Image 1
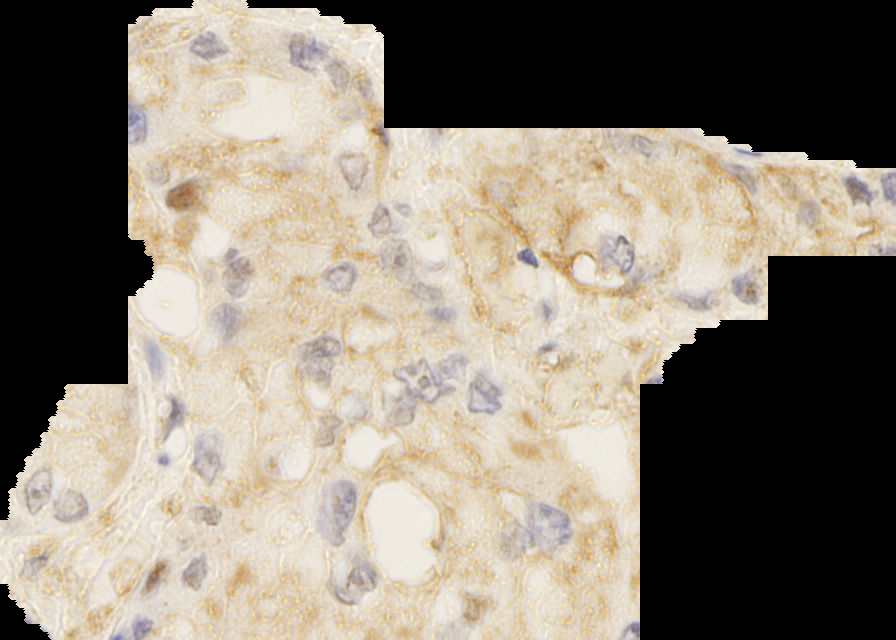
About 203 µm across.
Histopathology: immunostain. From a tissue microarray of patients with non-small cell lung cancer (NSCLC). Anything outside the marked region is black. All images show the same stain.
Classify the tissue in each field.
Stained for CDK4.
Tumor cells.
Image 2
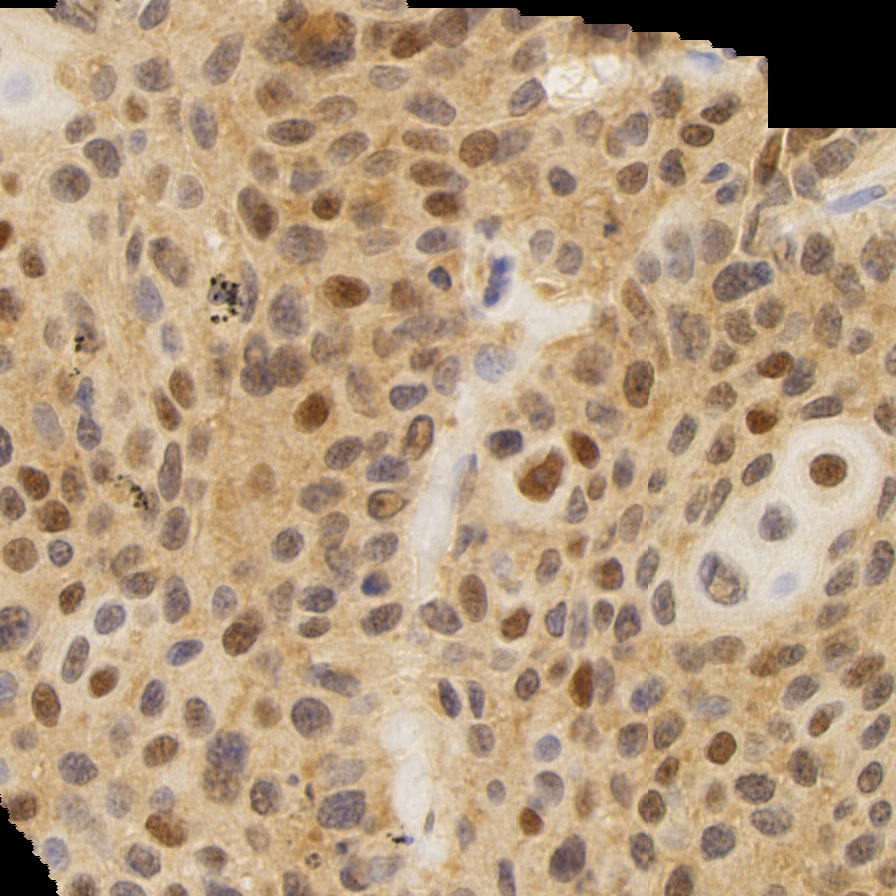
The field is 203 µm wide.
Tumor cells.